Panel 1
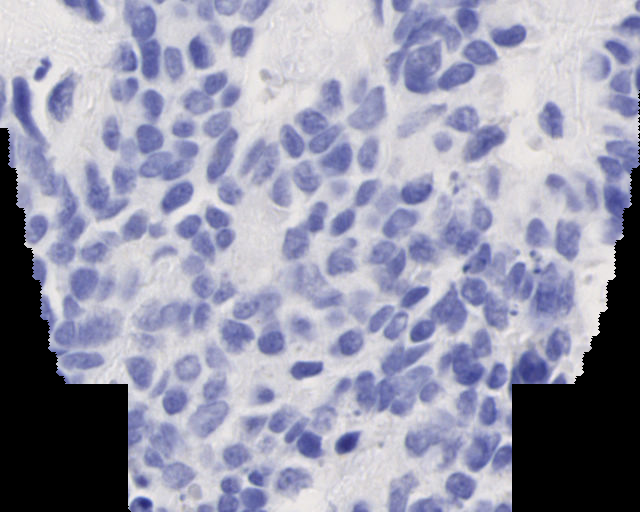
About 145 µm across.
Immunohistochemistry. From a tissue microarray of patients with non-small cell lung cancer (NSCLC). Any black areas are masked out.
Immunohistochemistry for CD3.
This field shows tumor cells.
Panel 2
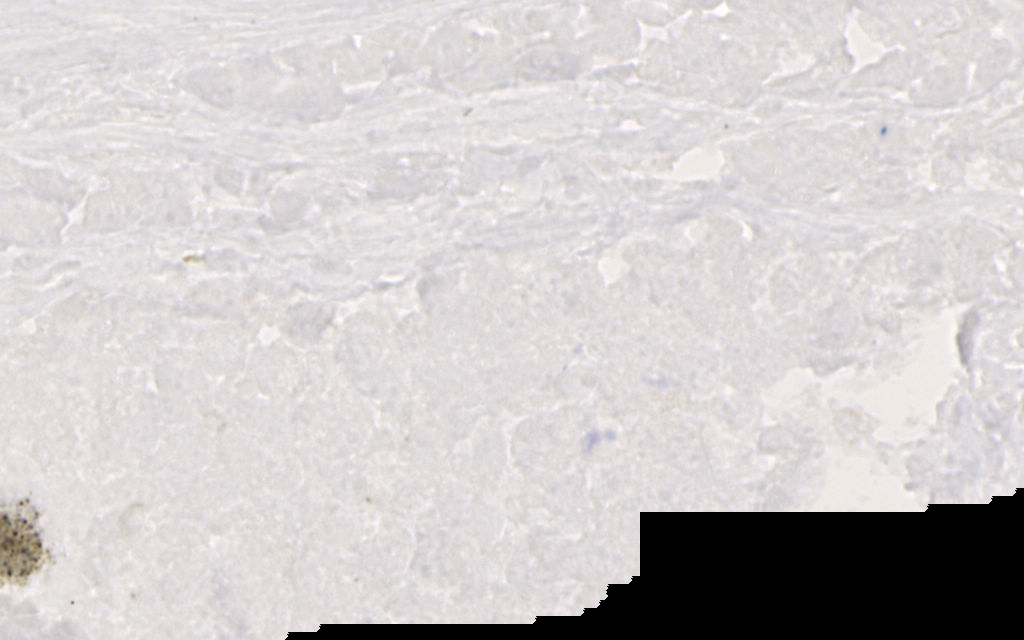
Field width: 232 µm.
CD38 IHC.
Predominantly necrosis.
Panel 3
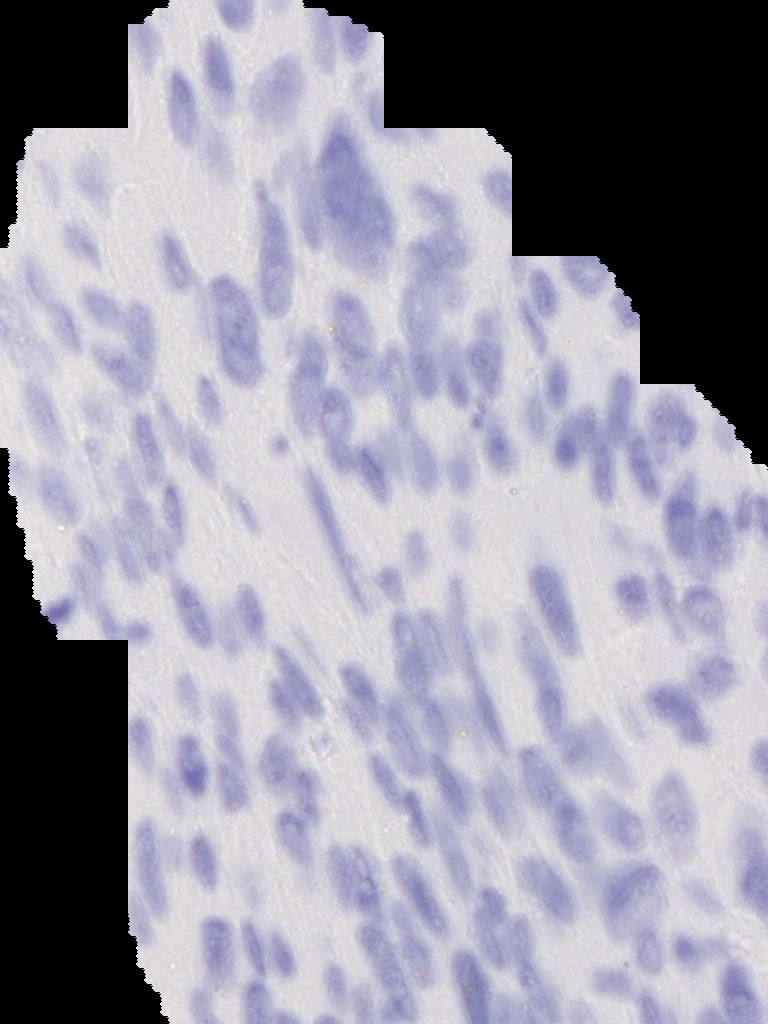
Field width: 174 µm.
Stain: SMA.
Tissue type: tumor cells.
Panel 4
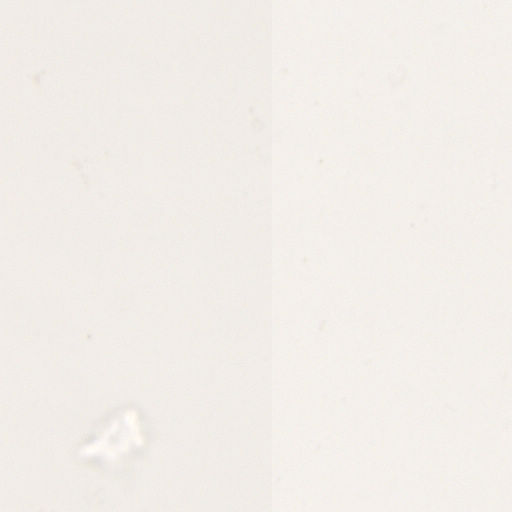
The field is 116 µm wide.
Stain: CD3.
Background.